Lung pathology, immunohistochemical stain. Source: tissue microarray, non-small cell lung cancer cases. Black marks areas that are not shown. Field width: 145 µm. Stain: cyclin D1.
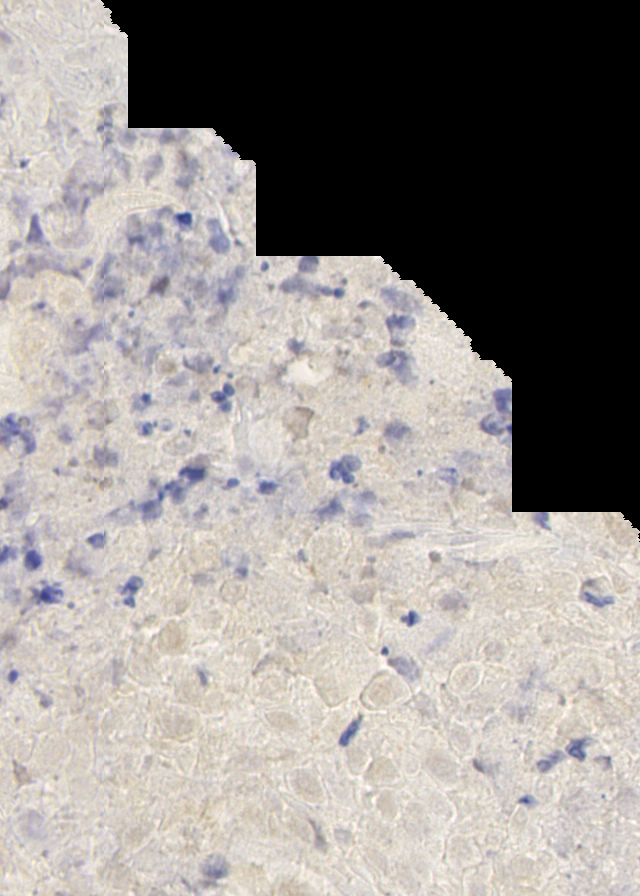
{"tissue": "necrosis"}